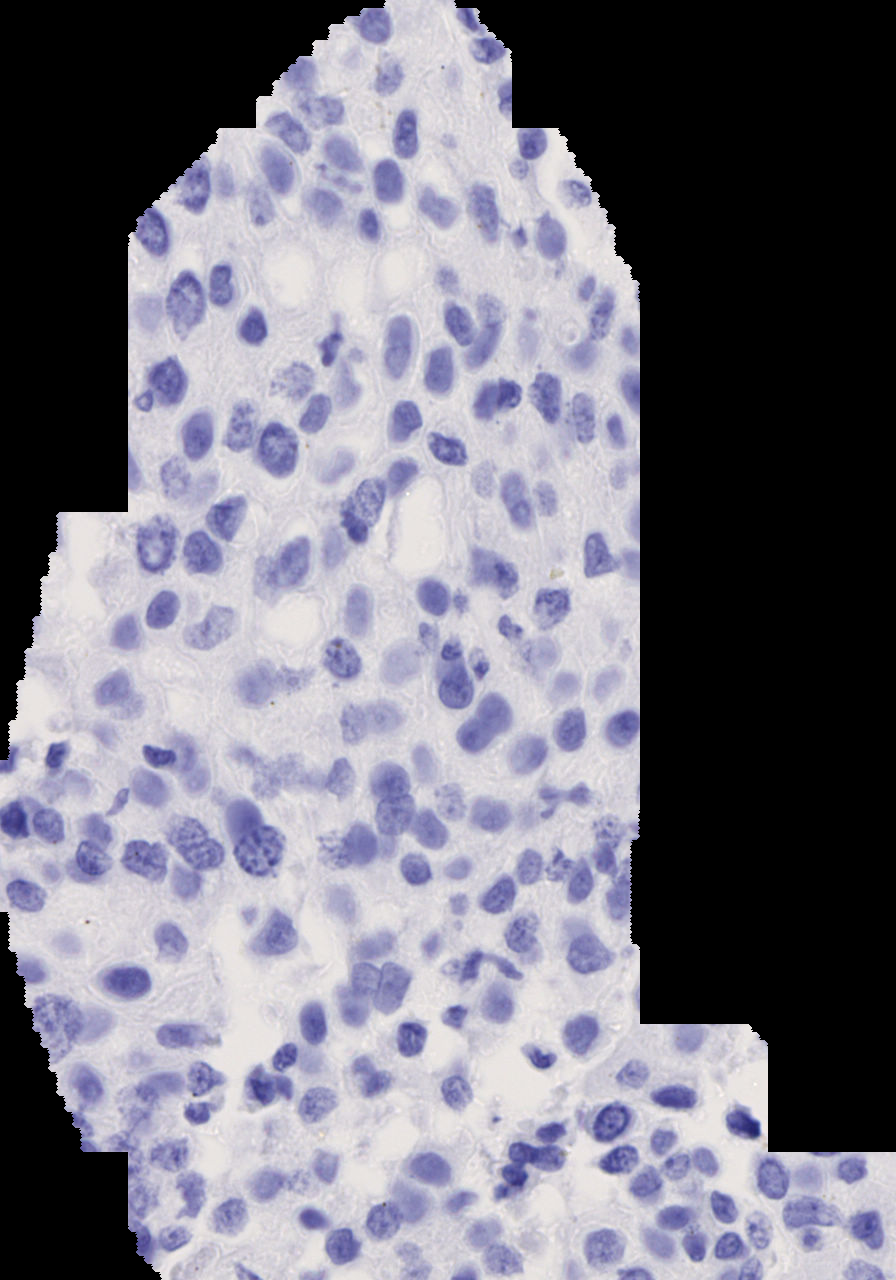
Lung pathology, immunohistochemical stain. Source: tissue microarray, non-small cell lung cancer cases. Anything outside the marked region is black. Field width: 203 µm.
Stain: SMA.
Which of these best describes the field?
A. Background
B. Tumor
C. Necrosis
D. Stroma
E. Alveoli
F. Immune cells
B. Tumor